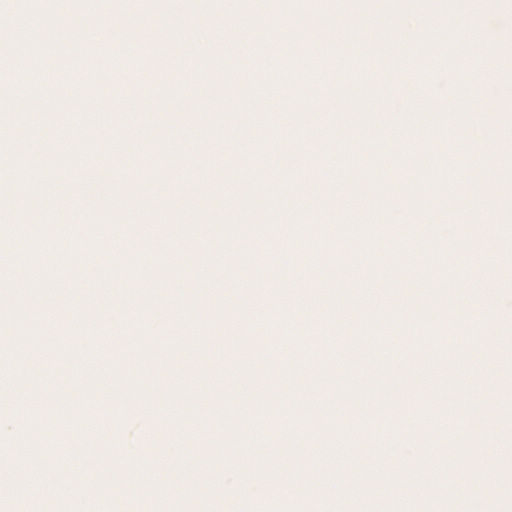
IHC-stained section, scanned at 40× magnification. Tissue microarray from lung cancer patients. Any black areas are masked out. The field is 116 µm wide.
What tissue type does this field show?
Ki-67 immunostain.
Background.